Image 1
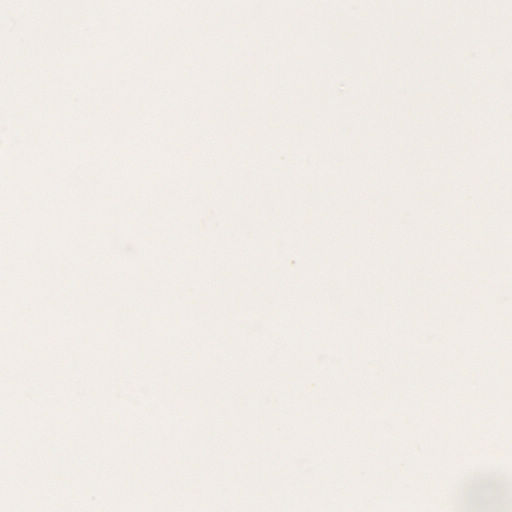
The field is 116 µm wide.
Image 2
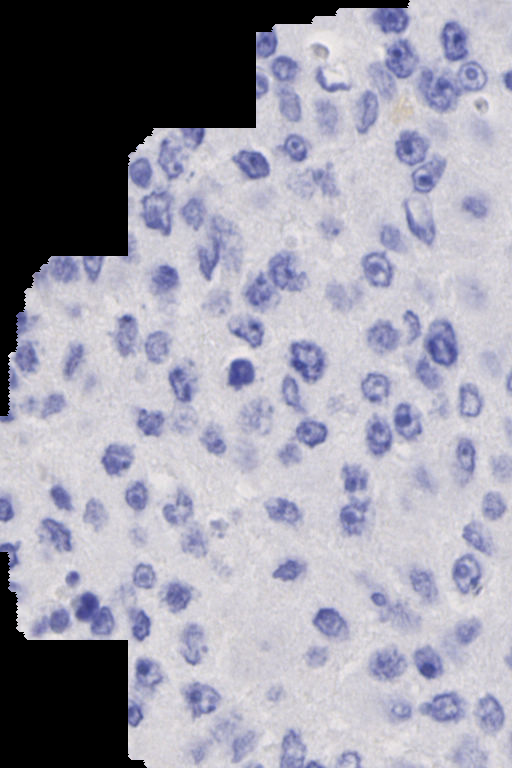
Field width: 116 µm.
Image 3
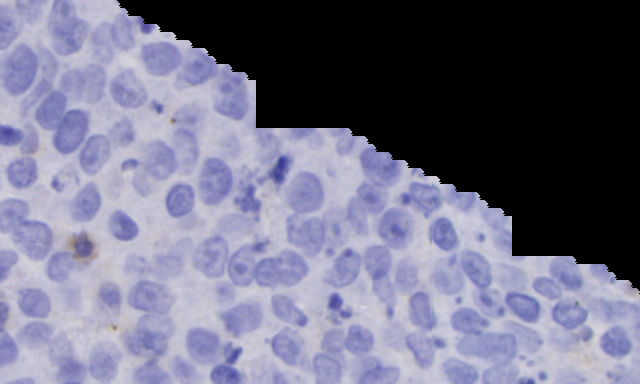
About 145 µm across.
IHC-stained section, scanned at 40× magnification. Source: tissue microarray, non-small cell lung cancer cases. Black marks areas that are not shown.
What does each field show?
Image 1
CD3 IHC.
Background.
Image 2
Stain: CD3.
Tumor cells.
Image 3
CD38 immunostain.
Tumor cells.